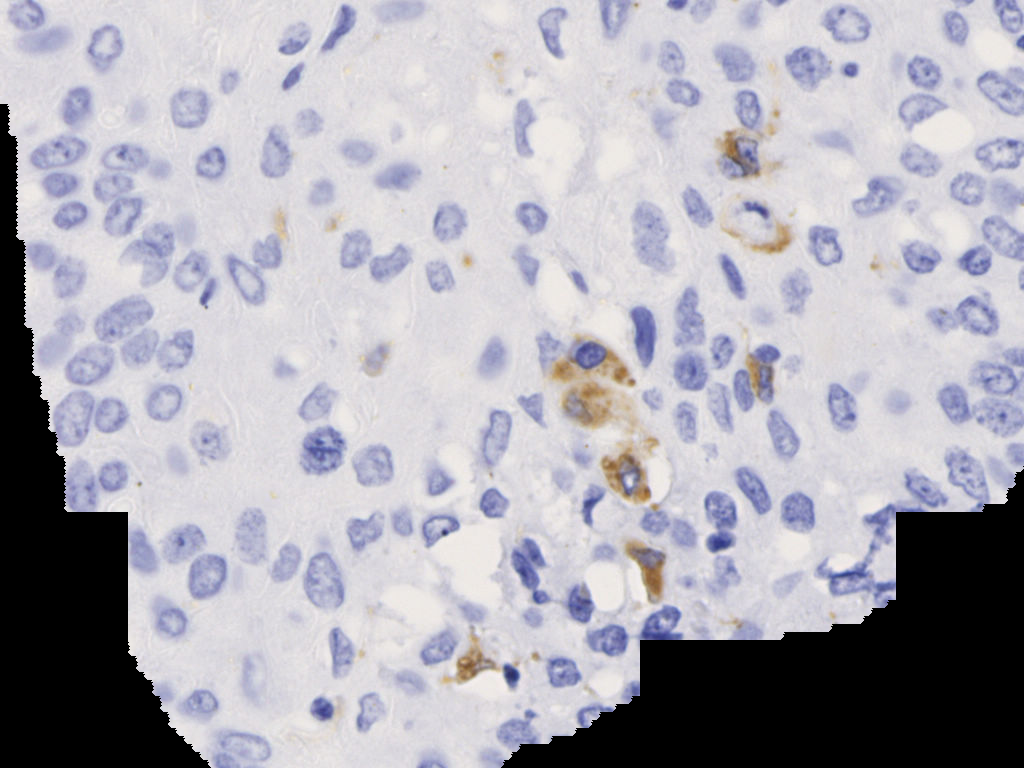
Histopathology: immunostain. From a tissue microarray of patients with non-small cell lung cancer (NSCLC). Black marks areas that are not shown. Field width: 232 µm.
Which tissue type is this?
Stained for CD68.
Tumor cells.